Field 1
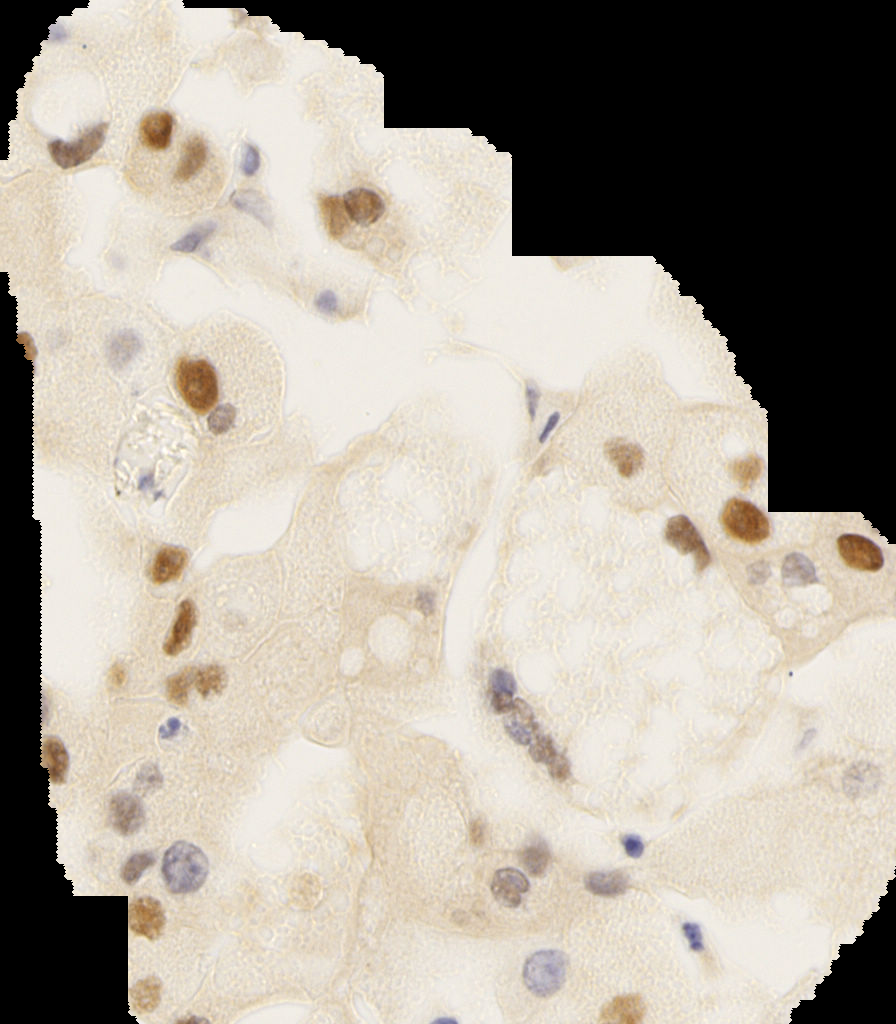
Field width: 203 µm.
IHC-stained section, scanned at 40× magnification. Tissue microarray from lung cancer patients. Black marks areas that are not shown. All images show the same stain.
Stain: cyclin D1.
Tissue type: tumor.
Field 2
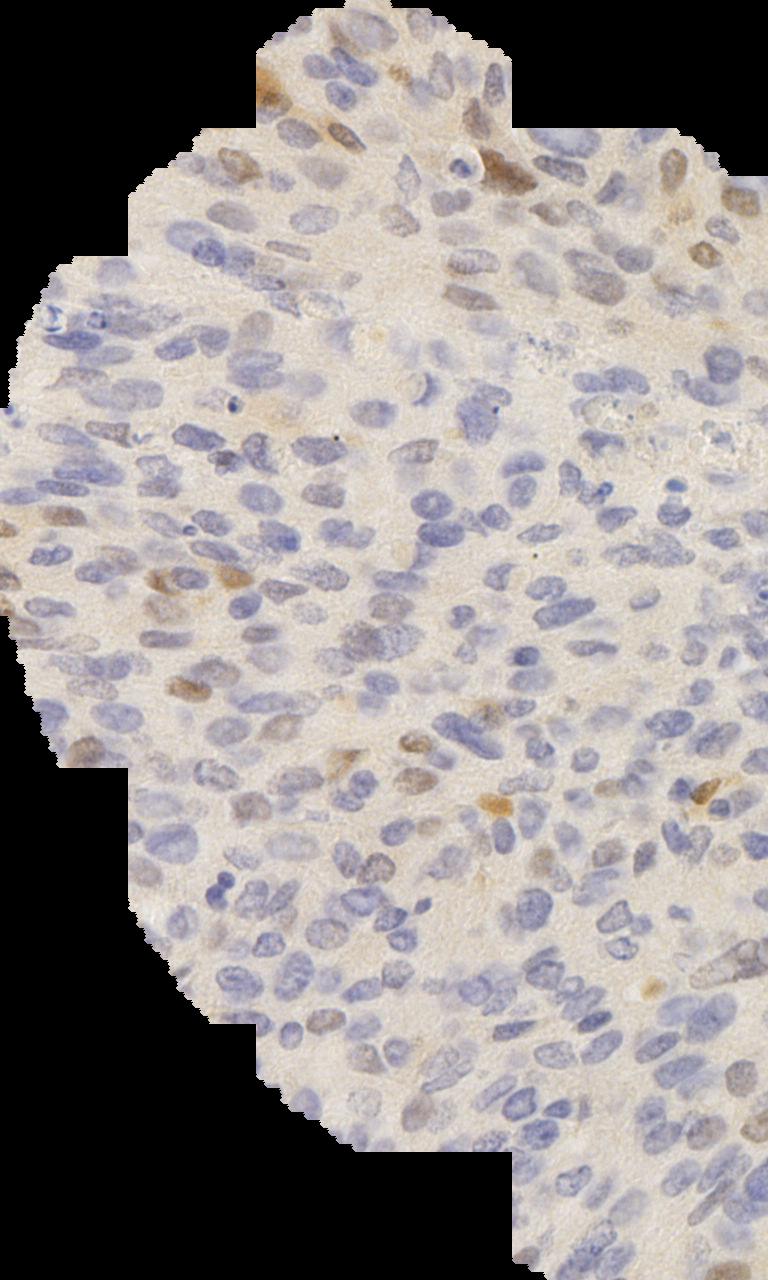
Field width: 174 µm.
Predominantly tumor.
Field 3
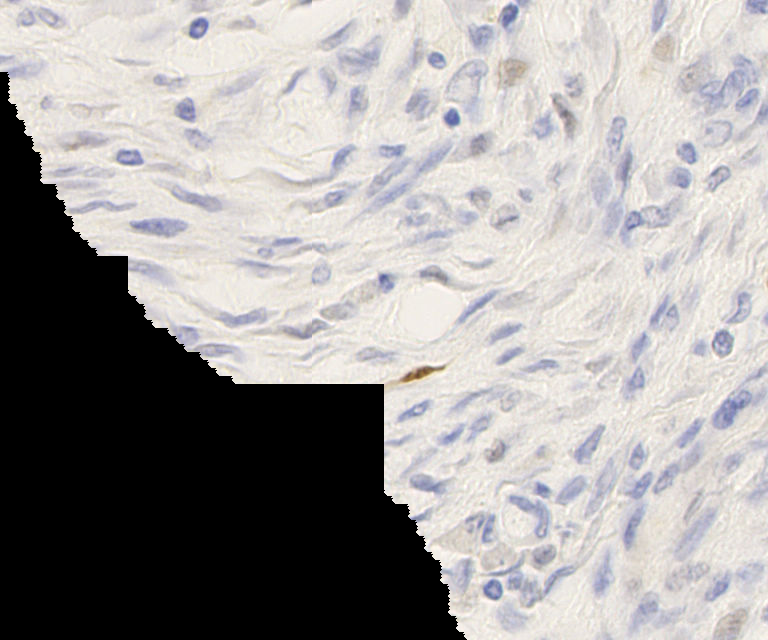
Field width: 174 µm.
The region was marked as stromal tissue.